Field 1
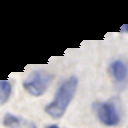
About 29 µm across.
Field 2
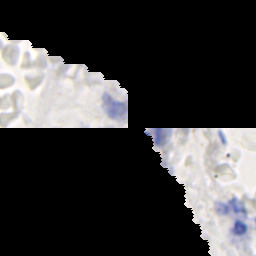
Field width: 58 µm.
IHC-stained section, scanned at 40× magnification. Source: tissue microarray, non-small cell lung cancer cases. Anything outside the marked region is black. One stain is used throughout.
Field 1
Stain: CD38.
Predominantly alveoli.
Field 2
Tissue type: alveoli.